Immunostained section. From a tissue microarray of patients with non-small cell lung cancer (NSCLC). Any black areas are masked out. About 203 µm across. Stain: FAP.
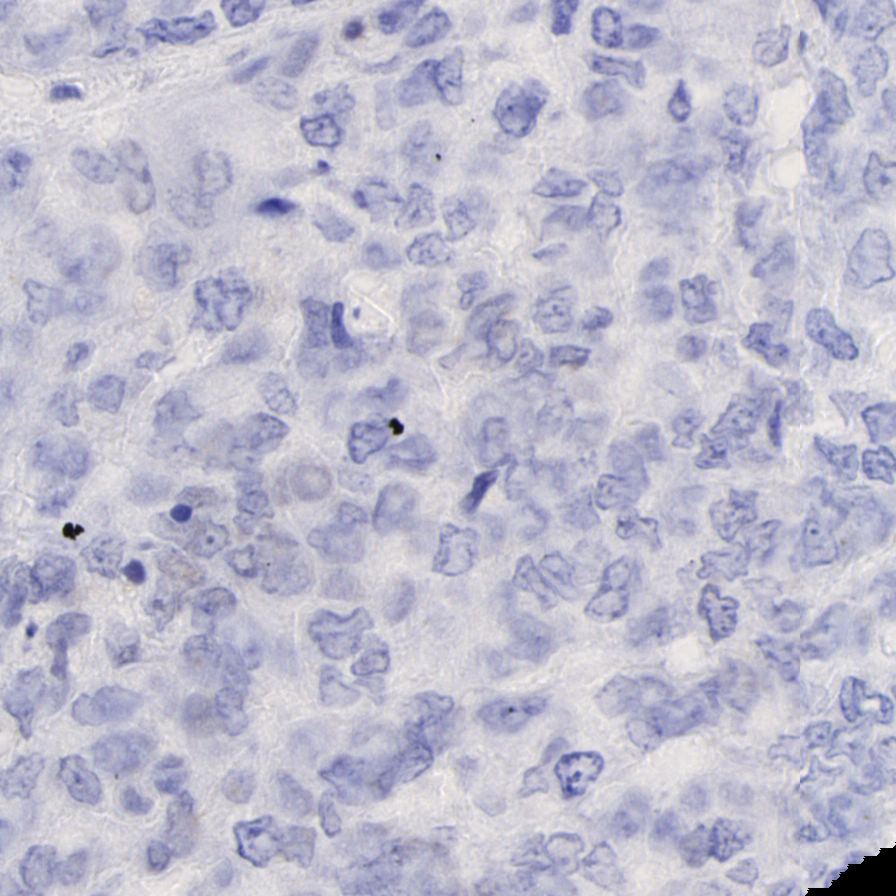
Tissue type: tumor cells.